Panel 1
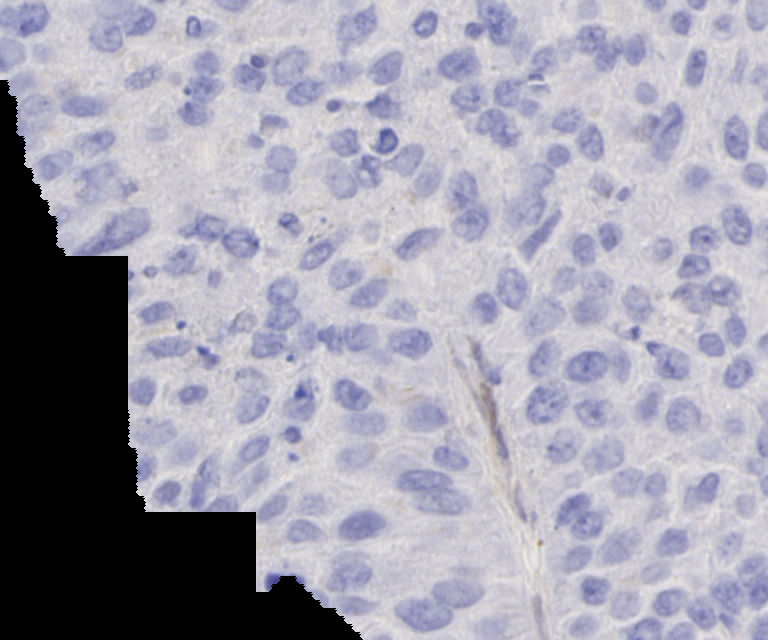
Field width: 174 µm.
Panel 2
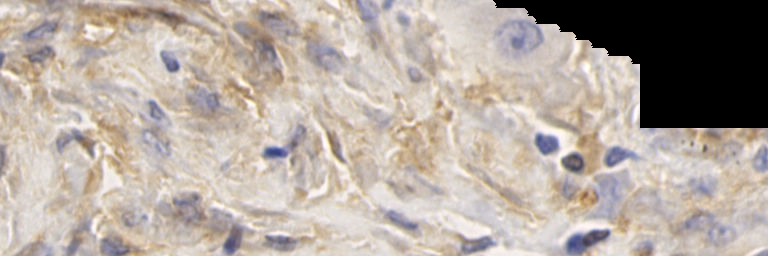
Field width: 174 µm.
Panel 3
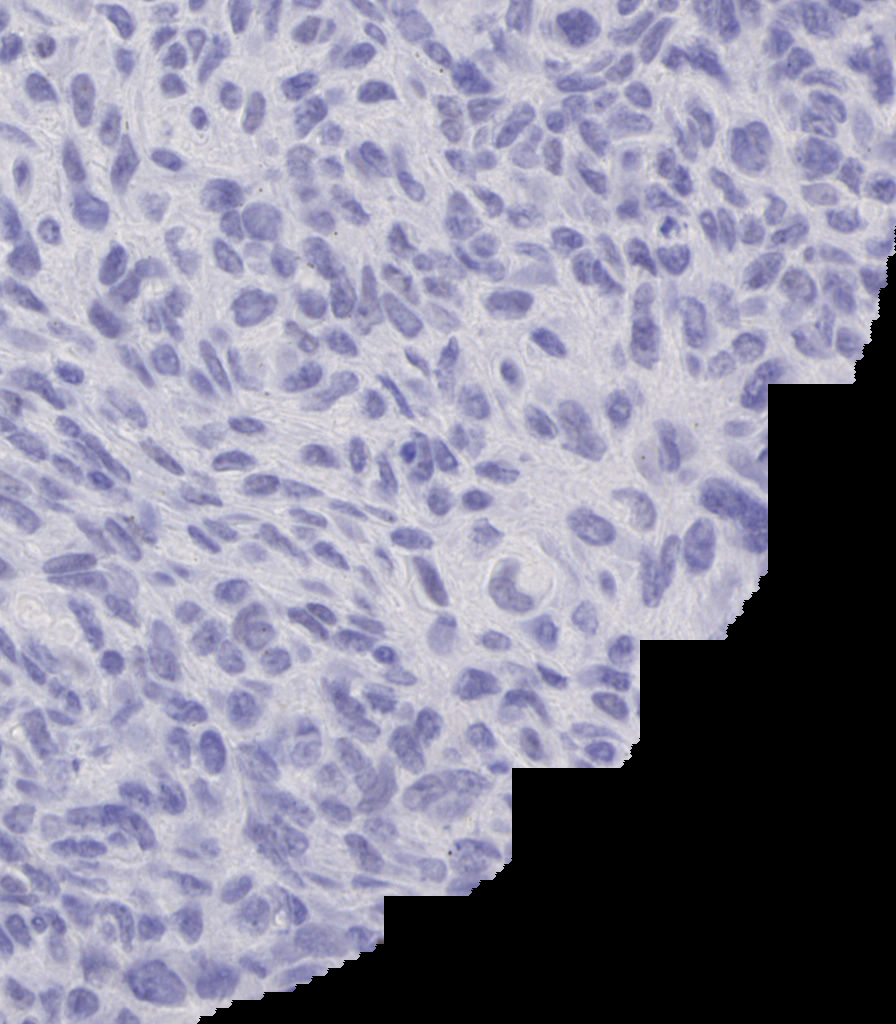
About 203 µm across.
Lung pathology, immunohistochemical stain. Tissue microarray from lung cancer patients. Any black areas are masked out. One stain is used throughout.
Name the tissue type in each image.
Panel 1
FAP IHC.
Tumor cells.
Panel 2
Stroma.
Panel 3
Tumor cells.